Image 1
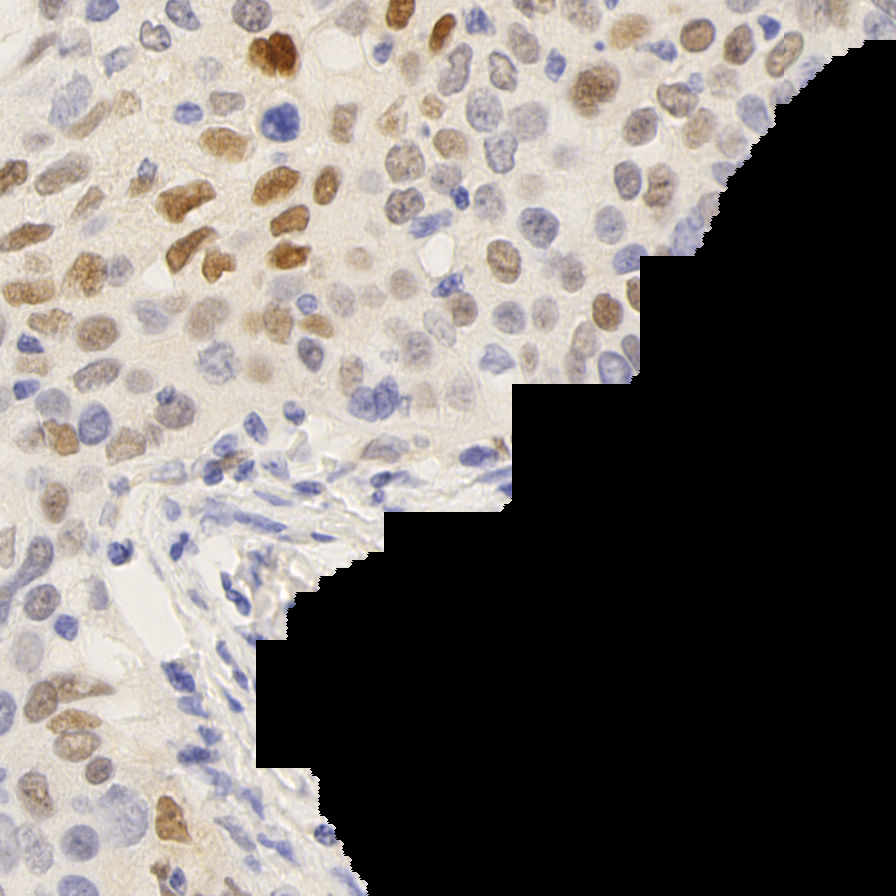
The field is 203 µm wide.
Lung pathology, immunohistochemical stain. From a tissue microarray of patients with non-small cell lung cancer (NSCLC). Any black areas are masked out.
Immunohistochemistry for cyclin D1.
{"tissue": "tumor"}
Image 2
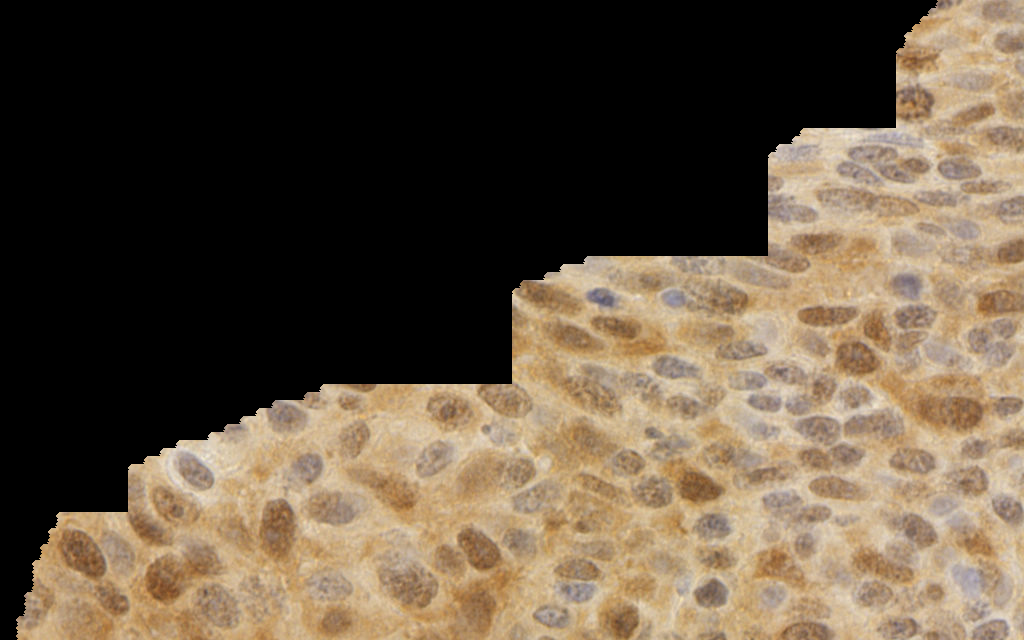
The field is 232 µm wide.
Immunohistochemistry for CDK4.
{"tissue": "tumor"}
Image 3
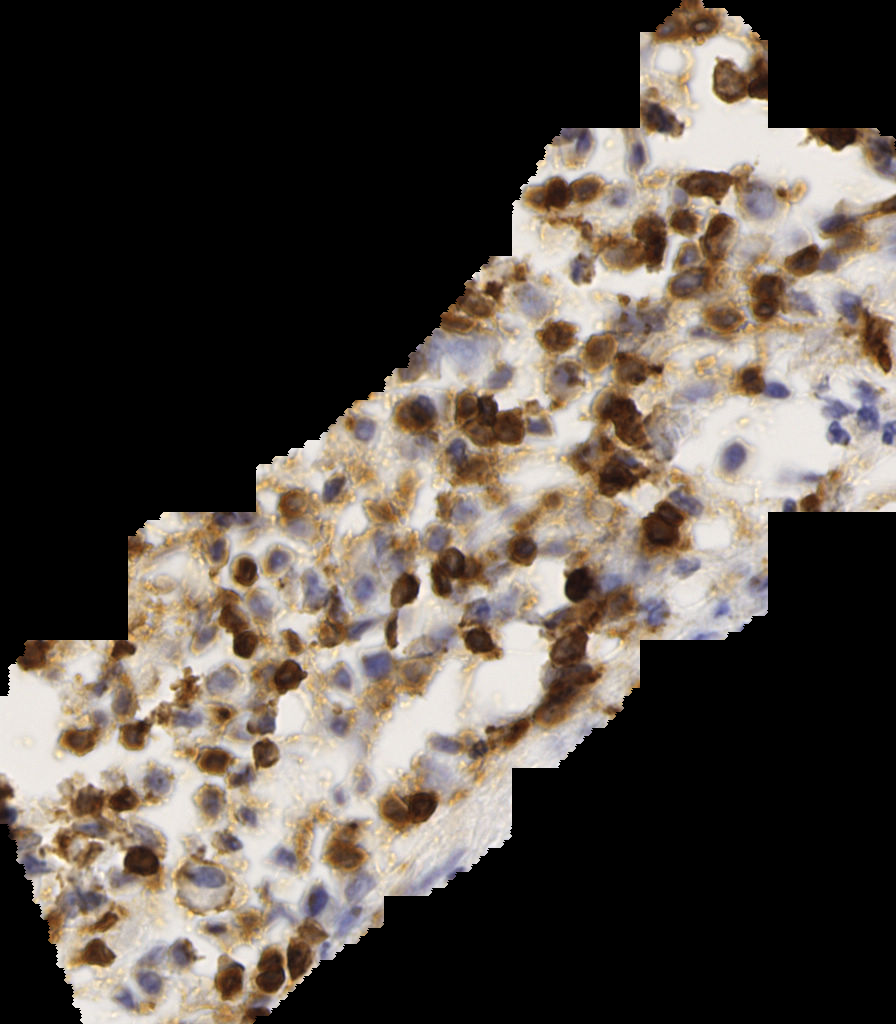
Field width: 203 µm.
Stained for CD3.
{"tissue": "immune cells"}